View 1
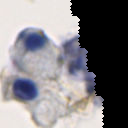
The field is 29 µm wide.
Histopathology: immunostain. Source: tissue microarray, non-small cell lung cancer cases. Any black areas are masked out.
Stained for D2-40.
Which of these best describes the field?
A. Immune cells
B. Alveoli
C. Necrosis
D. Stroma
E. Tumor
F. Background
B. Alveoli
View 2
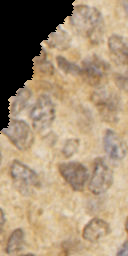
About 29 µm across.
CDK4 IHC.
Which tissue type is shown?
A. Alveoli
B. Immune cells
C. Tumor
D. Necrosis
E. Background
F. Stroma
C. Tumor